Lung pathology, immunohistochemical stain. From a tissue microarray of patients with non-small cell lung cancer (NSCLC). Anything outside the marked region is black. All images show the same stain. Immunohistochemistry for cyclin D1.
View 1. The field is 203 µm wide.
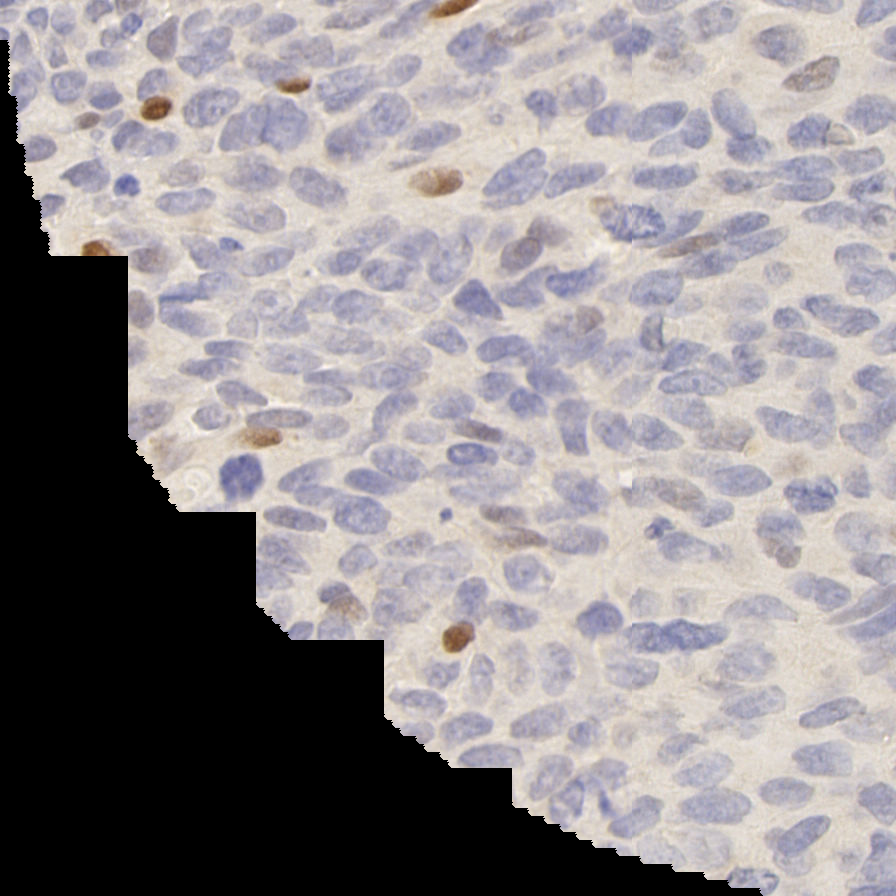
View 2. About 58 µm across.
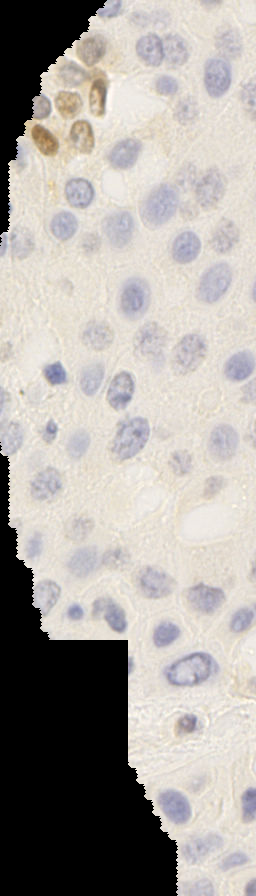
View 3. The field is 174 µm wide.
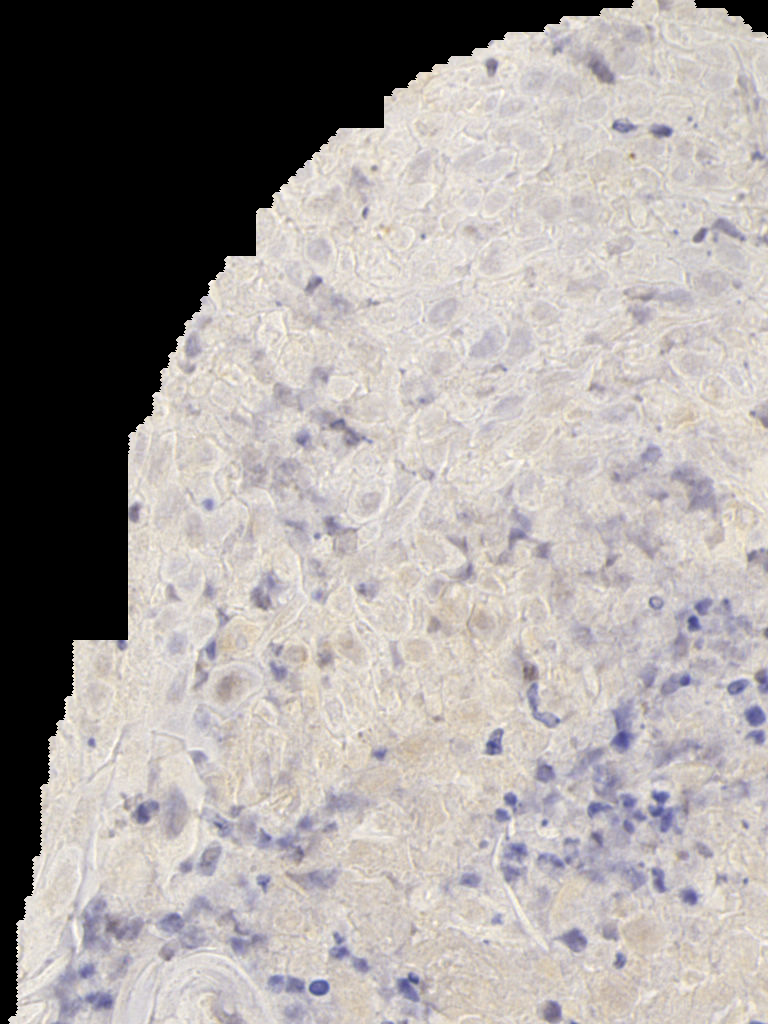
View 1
This field shows tumor.
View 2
The field consists mainly of tumor.
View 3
The field consists mainly of necrotic tissue.